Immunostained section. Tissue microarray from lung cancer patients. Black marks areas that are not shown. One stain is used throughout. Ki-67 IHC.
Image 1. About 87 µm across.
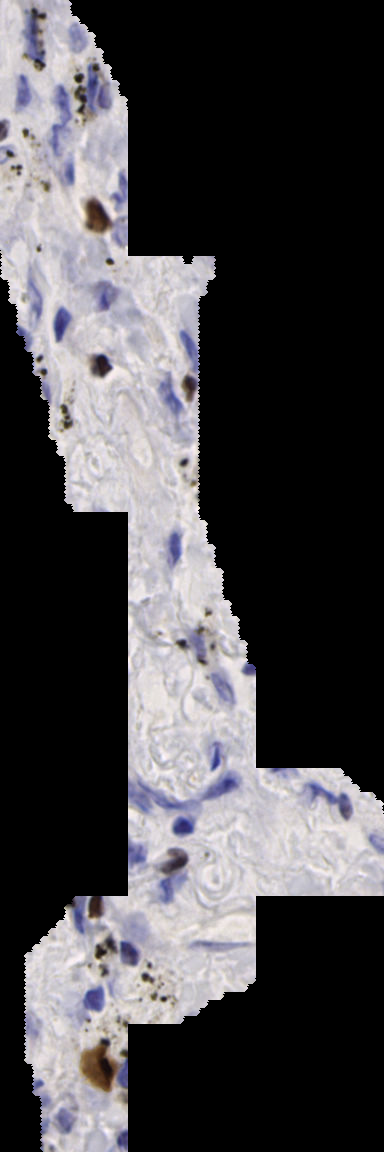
This field shows stroma.
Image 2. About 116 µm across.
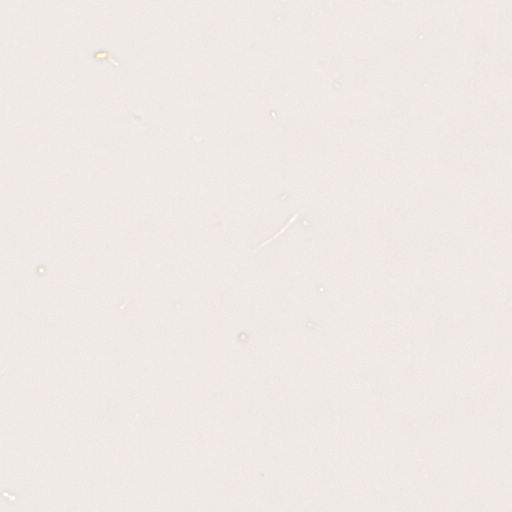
Tissue type: background.